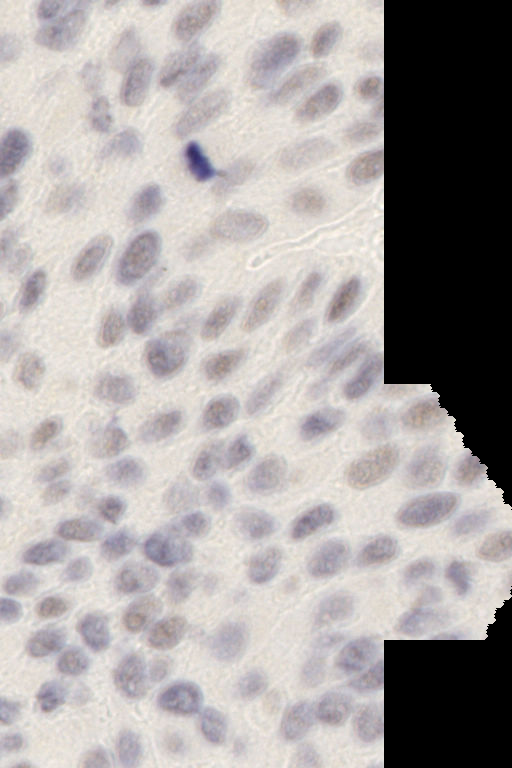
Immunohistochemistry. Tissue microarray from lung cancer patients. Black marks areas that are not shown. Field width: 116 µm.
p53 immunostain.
Predominantly tumor cells.